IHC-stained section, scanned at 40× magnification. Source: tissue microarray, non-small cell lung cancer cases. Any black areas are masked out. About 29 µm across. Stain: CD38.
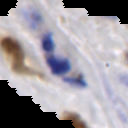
Tissue: stroma